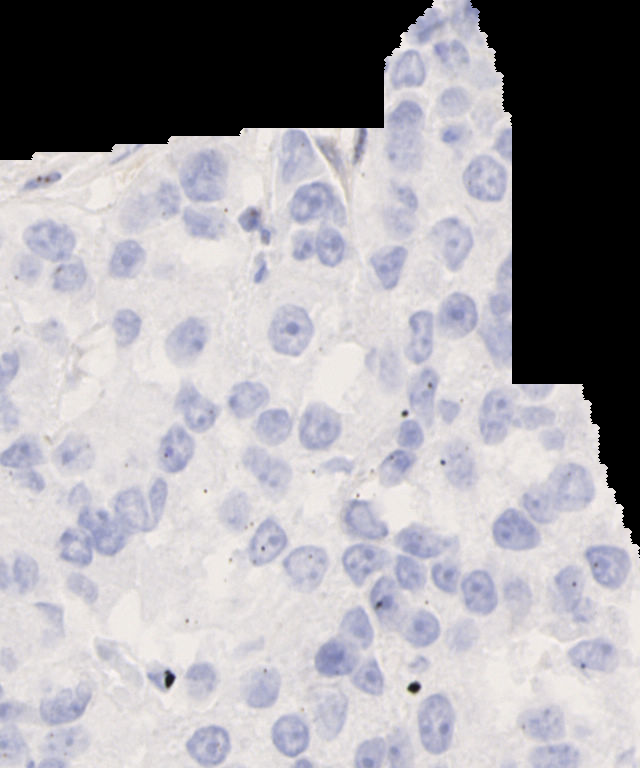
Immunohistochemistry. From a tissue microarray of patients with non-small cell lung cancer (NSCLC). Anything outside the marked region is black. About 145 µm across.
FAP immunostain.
The region was marked as tumor tissue.